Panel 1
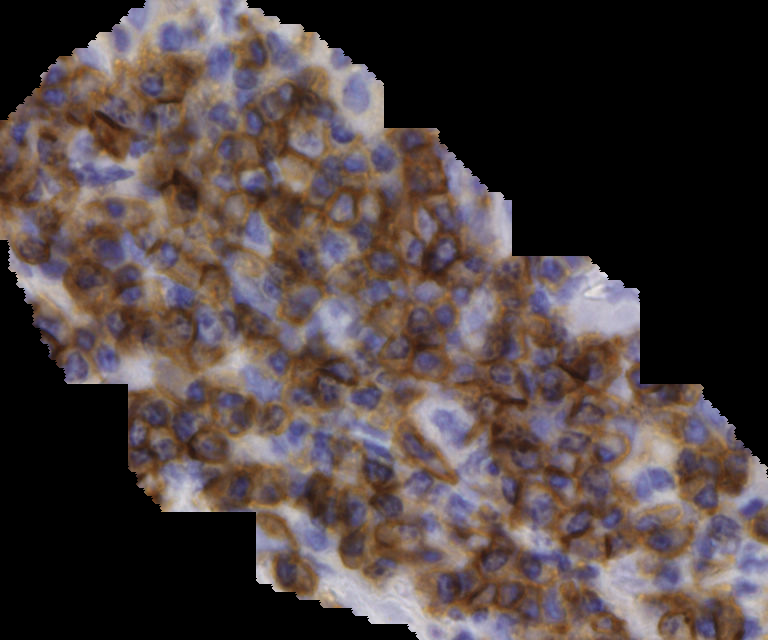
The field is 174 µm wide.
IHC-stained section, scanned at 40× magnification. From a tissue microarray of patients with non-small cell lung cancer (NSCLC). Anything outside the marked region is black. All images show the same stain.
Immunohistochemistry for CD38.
Predominantly immune cells.
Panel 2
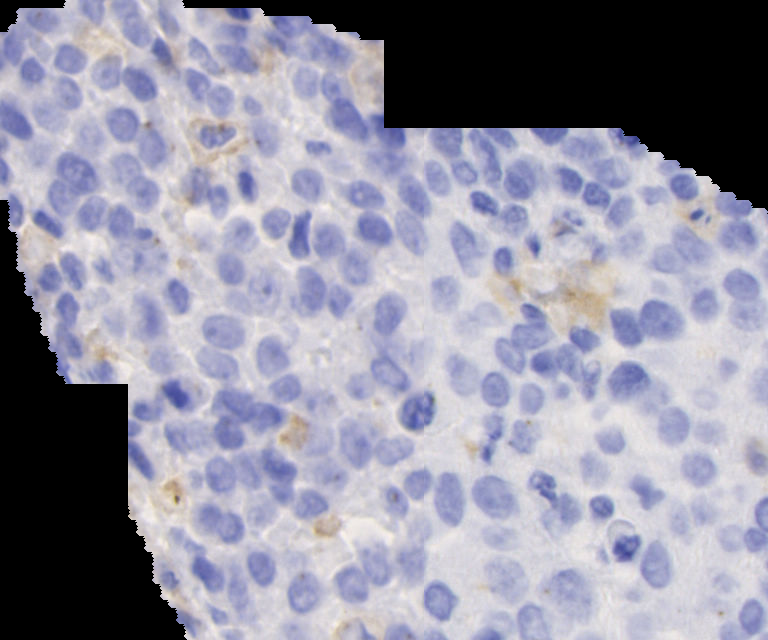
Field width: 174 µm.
The field consists mainly of tumor cells.
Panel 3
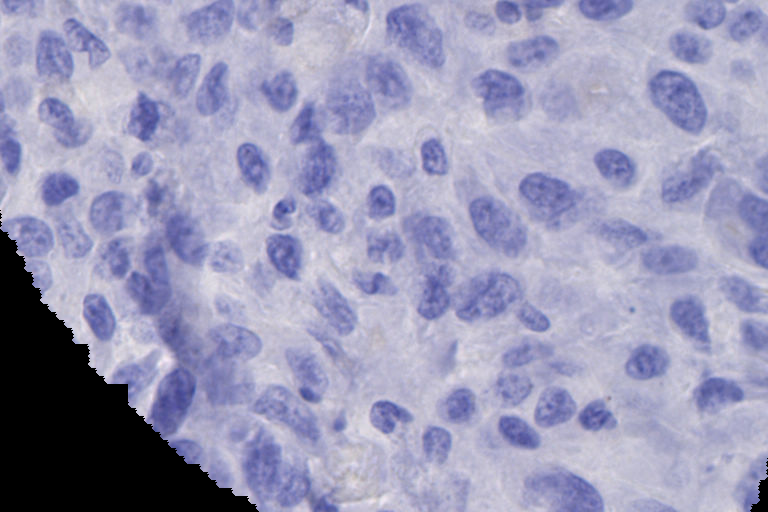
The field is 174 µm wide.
Tissue type: tumor cells.
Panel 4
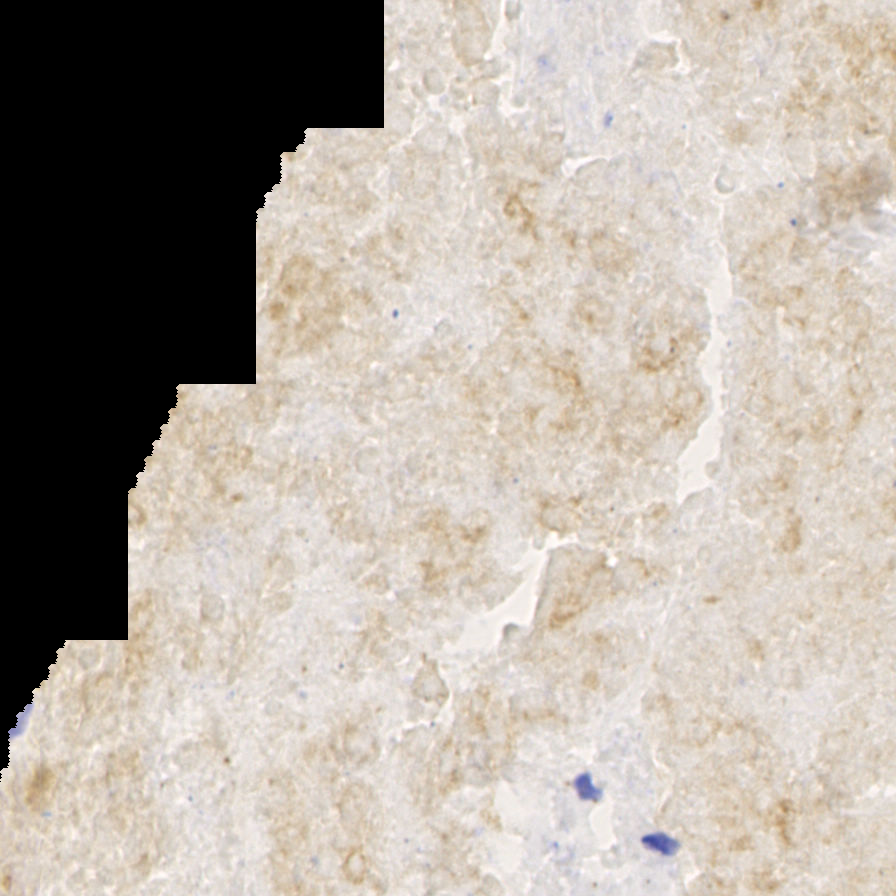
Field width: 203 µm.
Necrotic tissue.